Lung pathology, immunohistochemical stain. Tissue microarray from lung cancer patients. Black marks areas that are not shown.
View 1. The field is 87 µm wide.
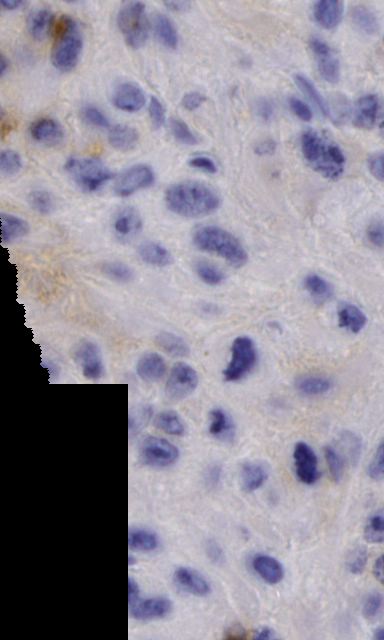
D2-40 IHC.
Predominantly tumor.
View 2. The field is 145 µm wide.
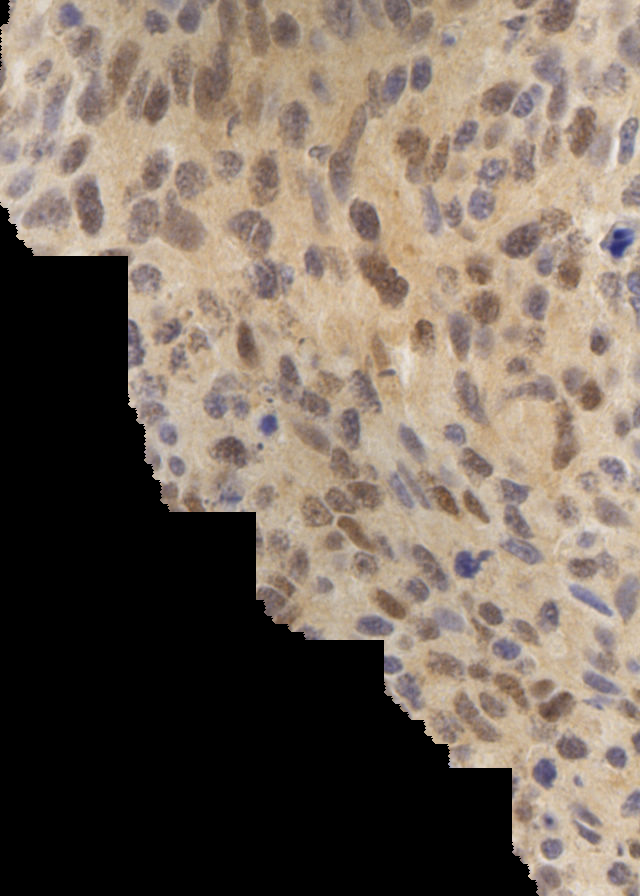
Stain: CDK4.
This field shows tumor.
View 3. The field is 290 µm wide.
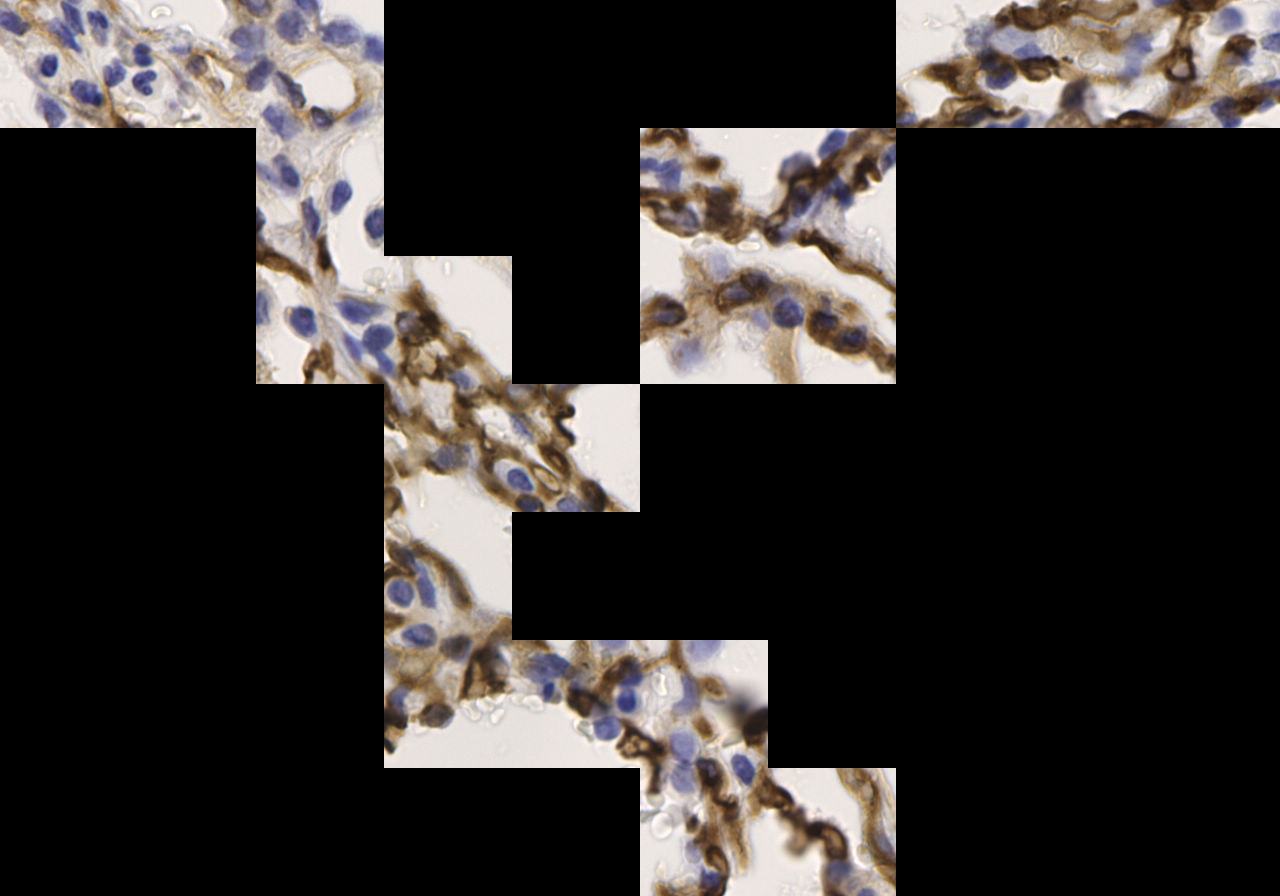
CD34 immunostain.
Predominantly alveoli.
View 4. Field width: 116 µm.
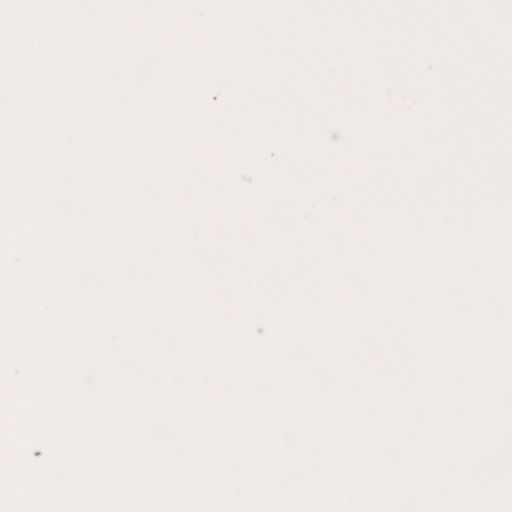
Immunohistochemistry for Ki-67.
Labeled "background".